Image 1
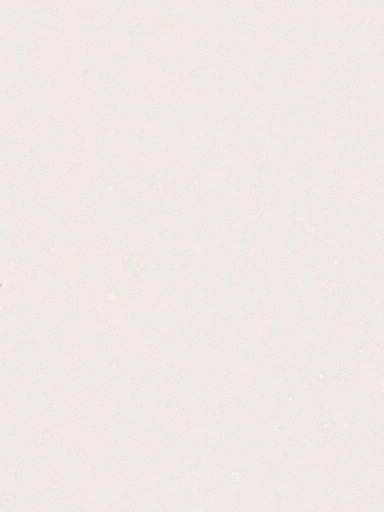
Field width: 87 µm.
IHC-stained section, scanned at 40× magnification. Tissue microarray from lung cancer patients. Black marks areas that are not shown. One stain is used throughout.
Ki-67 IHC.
Tissue type: background.
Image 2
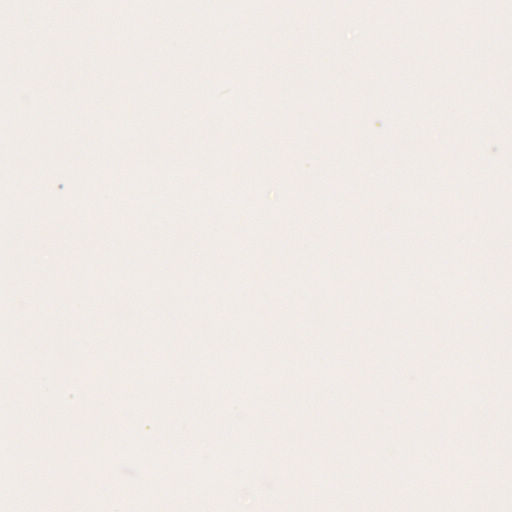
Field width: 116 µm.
Background.